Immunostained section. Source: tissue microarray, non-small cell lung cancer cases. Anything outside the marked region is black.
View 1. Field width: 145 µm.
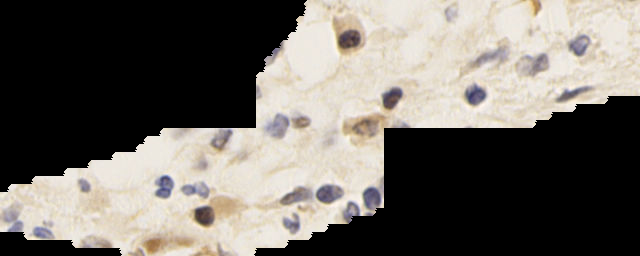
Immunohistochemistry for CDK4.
This field shows stromal tissue.
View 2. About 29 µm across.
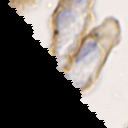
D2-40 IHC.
Alveolar tissue.
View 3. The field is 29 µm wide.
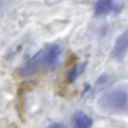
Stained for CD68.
The field consists mainly of alveolar tissue.
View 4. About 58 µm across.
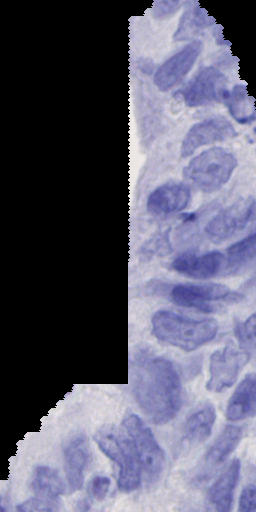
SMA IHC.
This field shows tumor tissue.
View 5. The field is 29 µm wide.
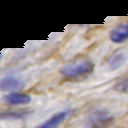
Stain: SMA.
Stromal tissue.
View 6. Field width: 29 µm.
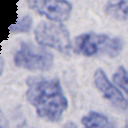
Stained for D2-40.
Tissue type: tumor tissue.